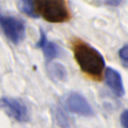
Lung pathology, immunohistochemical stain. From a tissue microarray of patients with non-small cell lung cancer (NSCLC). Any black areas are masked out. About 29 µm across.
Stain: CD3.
Tissue type: alveolar tissue.